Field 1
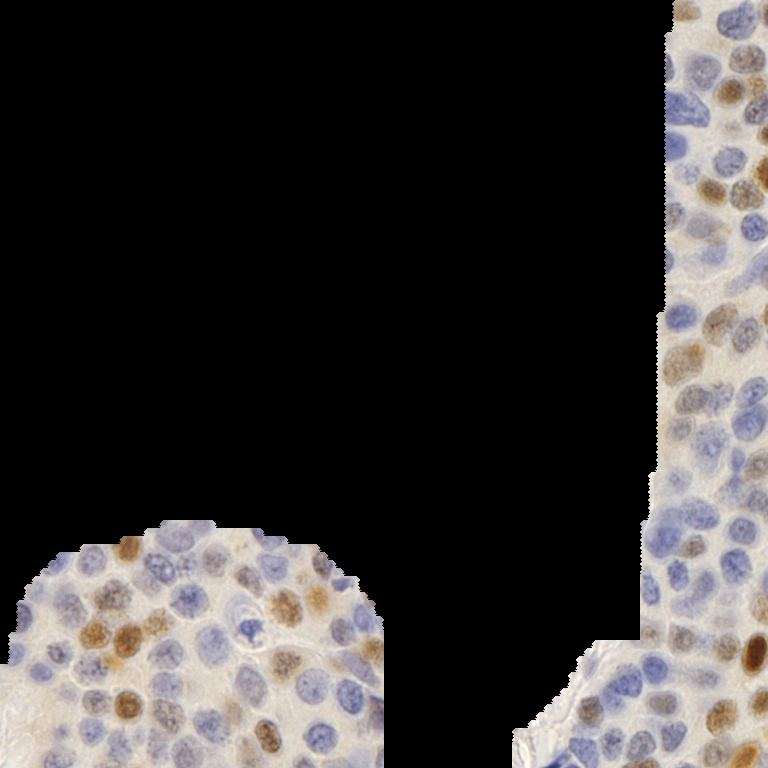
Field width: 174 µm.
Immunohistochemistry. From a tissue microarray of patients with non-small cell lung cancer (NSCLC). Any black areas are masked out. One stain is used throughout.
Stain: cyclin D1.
{"tissue": "tumor"}
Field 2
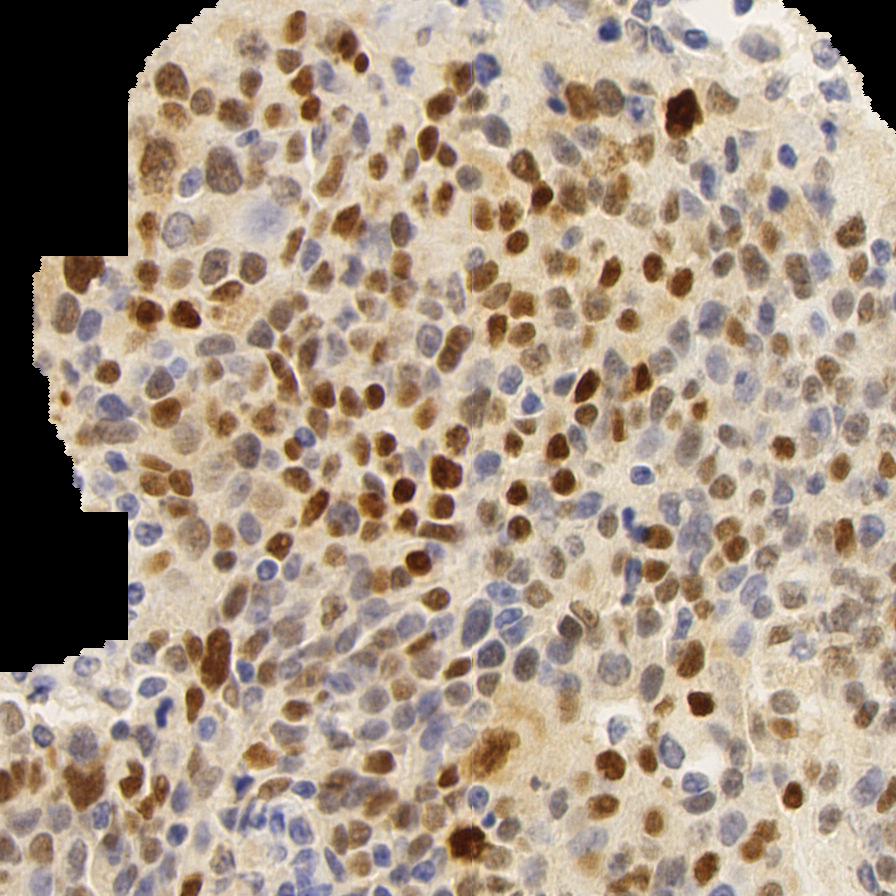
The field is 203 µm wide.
{"tissue": "tumor"}
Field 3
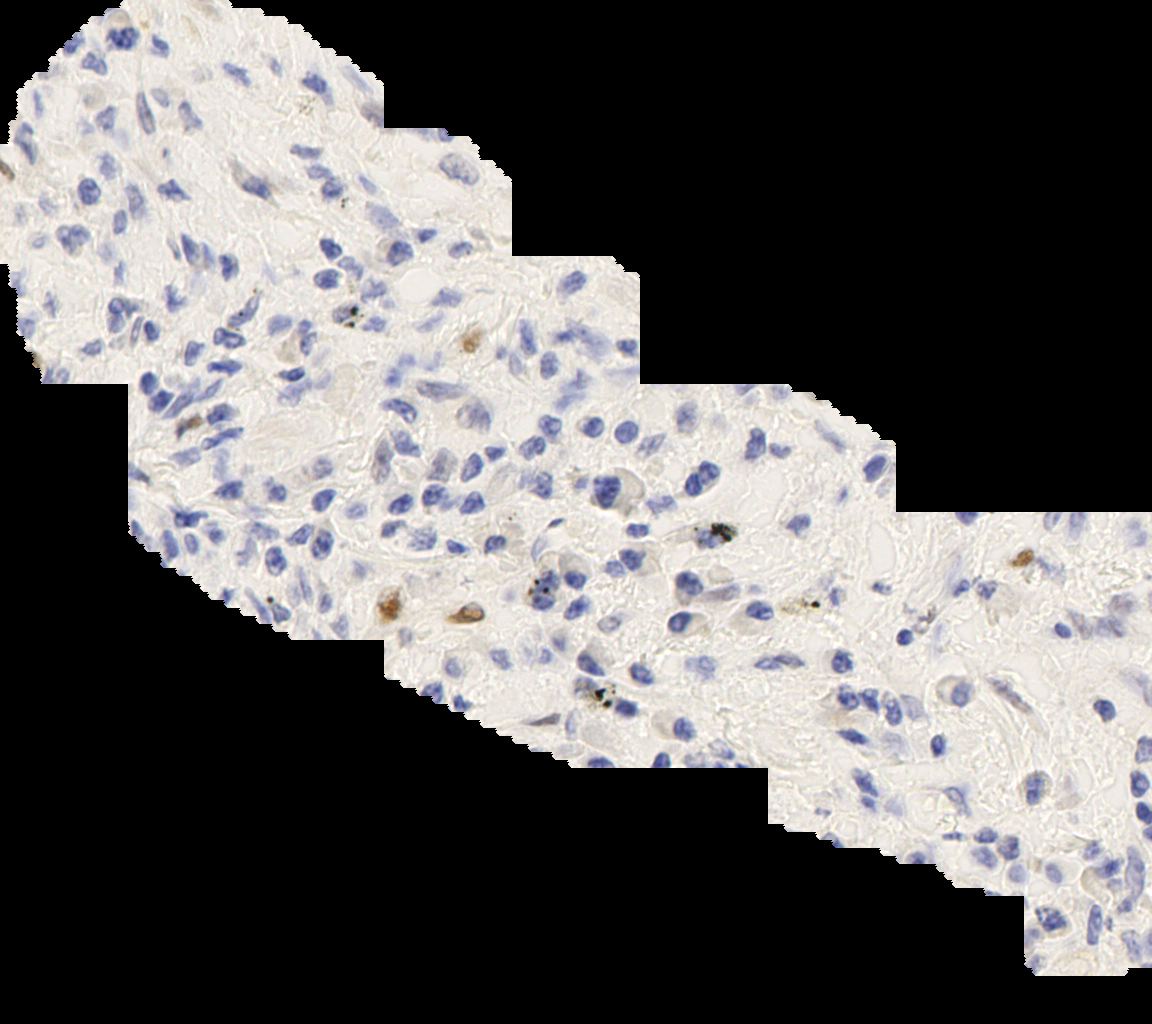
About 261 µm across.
{"tissue": "stroma"}